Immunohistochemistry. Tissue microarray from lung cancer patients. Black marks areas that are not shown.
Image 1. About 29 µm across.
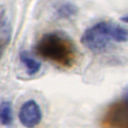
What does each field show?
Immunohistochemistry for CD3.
Alveoli.
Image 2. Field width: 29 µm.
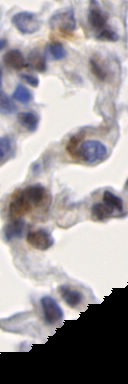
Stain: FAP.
Alveoli.
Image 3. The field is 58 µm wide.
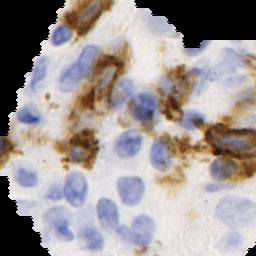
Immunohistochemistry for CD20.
Immune cells.
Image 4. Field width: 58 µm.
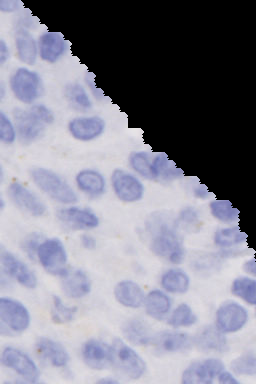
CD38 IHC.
Tumor tissue.
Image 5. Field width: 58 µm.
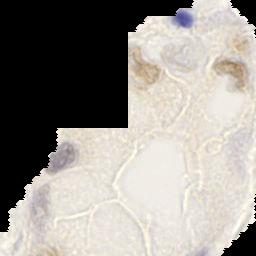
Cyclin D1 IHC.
Tumor tissue.
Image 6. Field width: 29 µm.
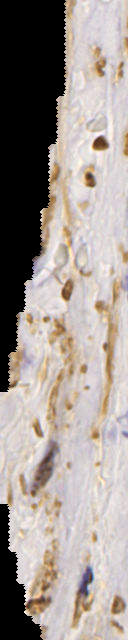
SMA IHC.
Stromal tissue.